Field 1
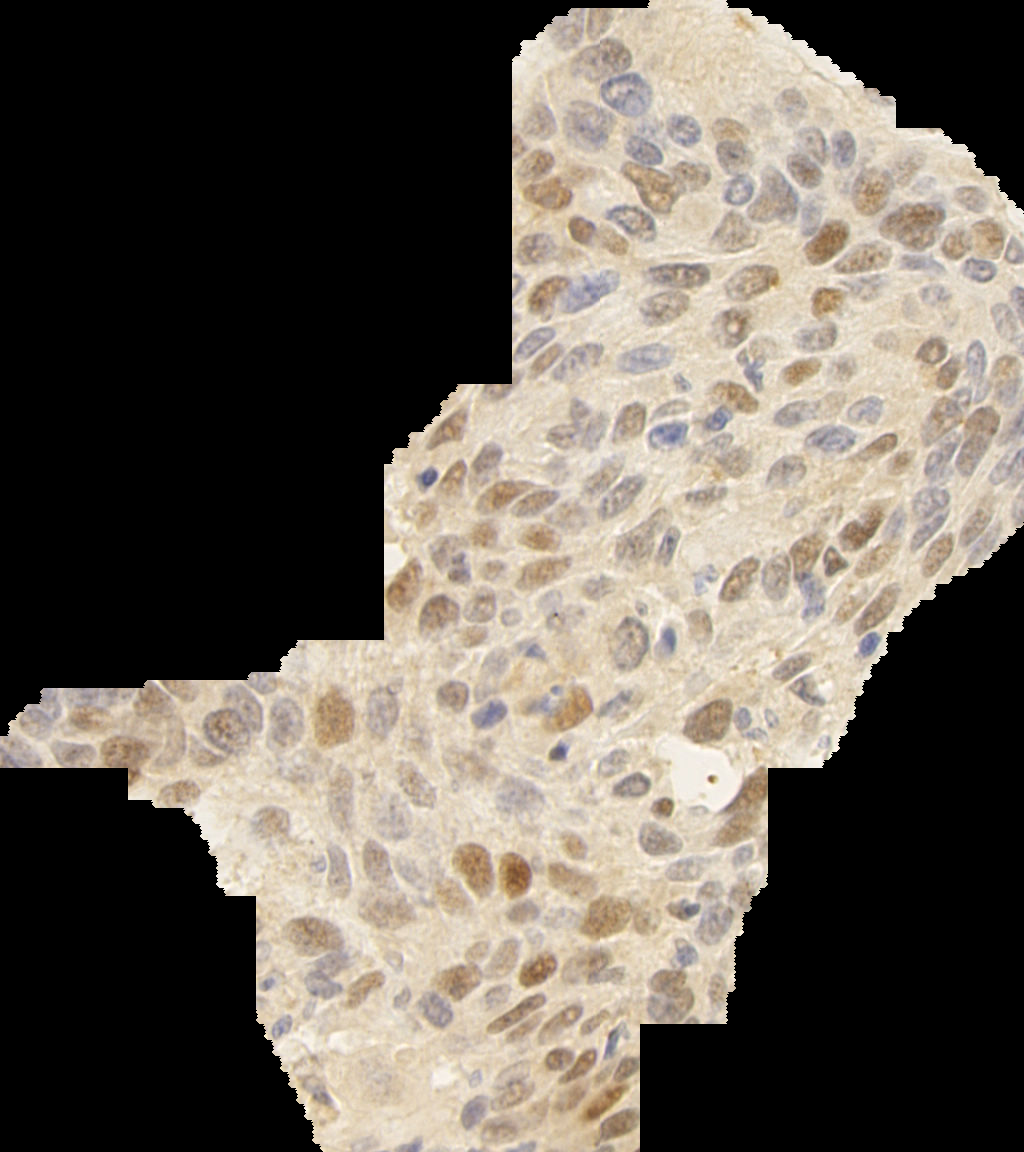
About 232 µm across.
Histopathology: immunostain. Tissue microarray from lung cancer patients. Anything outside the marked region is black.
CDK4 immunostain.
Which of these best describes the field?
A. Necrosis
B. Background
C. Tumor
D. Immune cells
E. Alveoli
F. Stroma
C. Tumor
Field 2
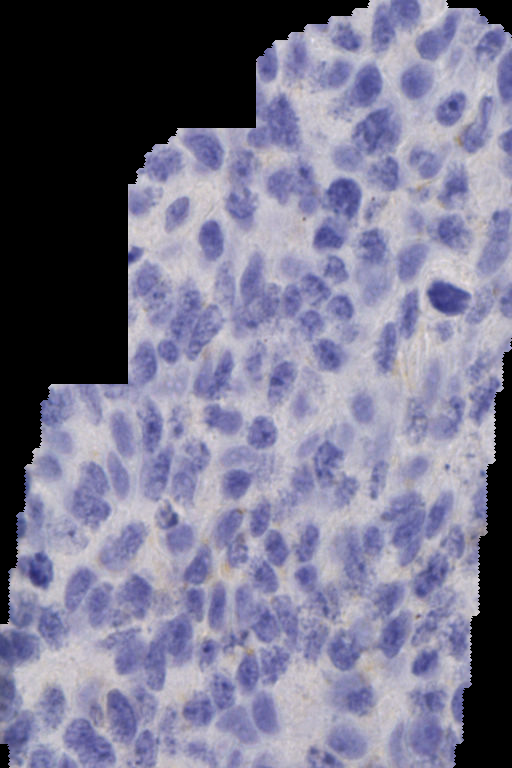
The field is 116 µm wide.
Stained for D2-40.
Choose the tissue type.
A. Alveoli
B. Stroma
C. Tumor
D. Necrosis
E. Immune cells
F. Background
C. Tumor